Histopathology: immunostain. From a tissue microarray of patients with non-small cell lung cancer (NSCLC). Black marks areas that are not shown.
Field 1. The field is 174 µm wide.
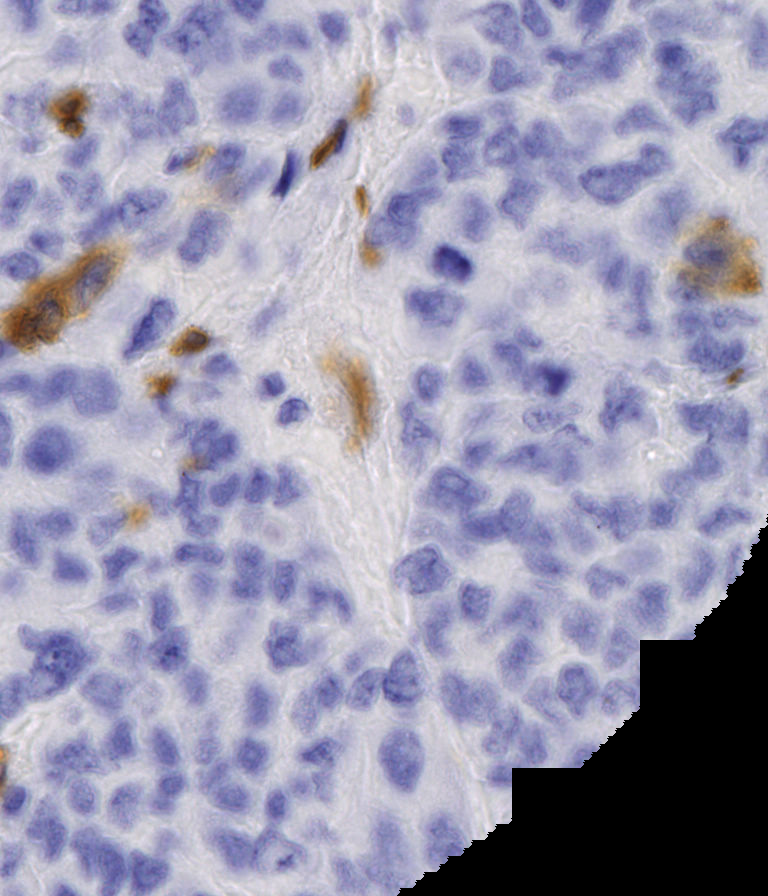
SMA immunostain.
The region was marked as tumor tissue.
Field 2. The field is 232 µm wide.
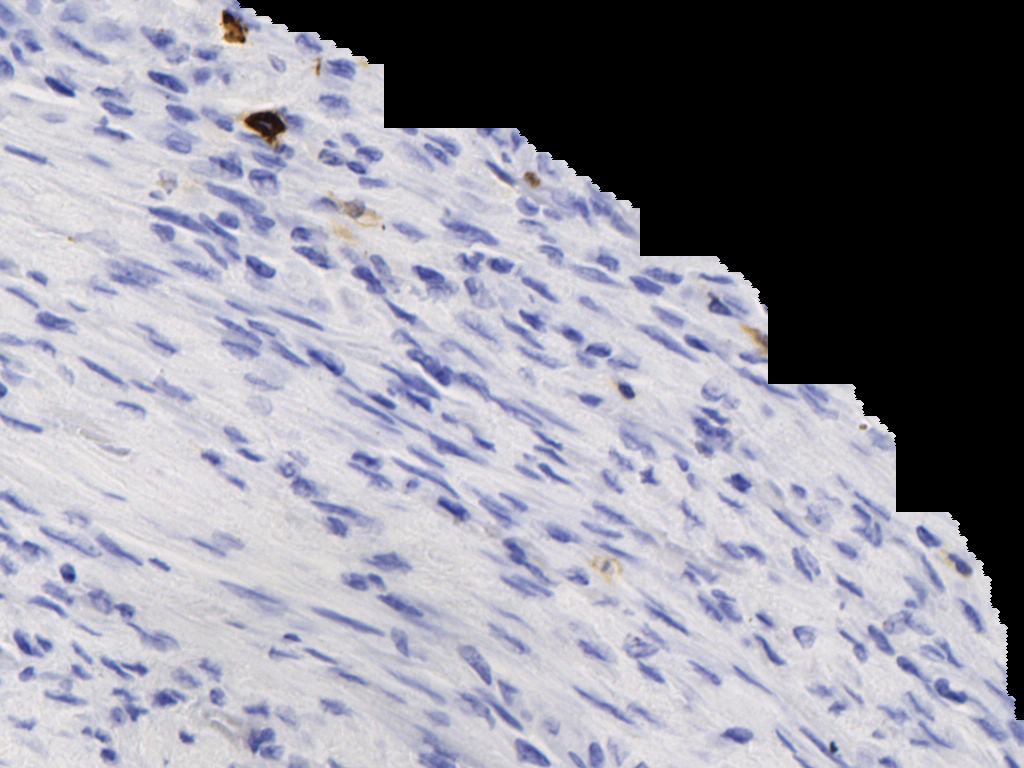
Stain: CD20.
This field shows stroma.